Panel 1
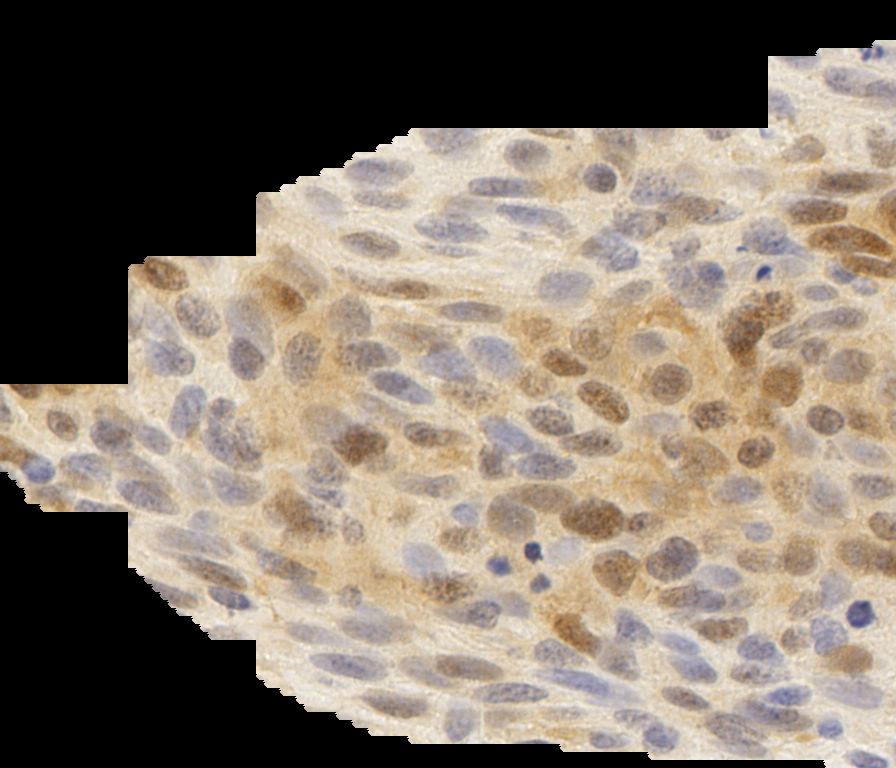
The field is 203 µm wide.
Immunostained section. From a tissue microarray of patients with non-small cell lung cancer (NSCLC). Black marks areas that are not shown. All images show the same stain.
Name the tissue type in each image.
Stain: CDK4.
Tumor.
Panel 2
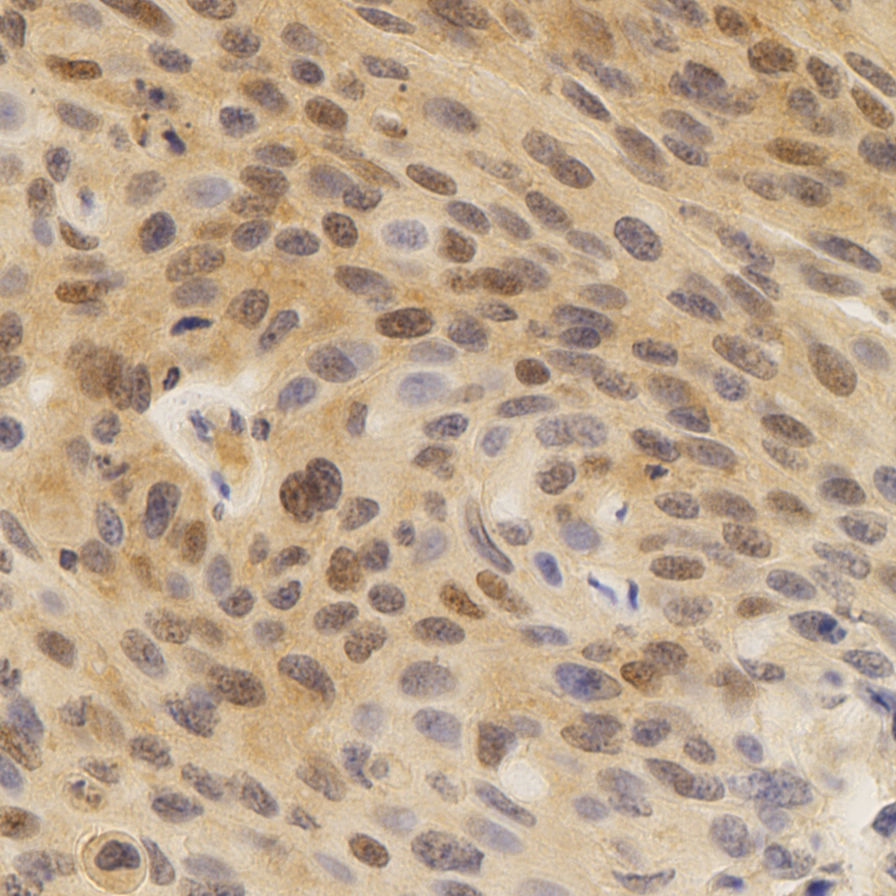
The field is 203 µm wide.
Tumor.